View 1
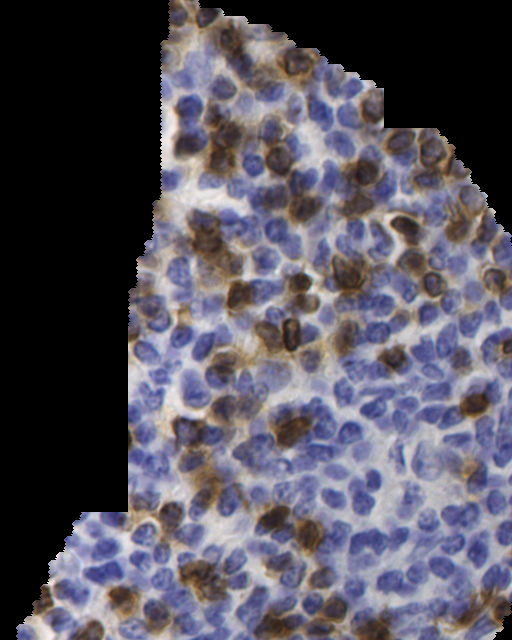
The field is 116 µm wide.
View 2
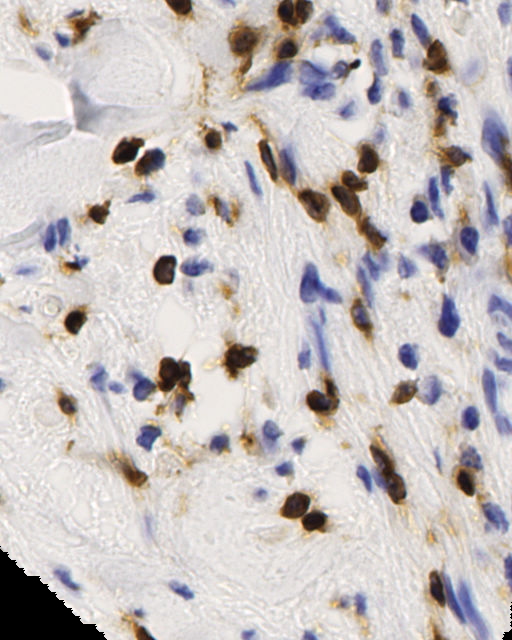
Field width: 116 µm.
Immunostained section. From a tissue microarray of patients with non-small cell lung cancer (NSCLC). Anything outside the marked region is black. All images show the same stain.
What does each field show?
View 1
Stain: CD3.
Immune cells.
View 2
Stromal tissue.